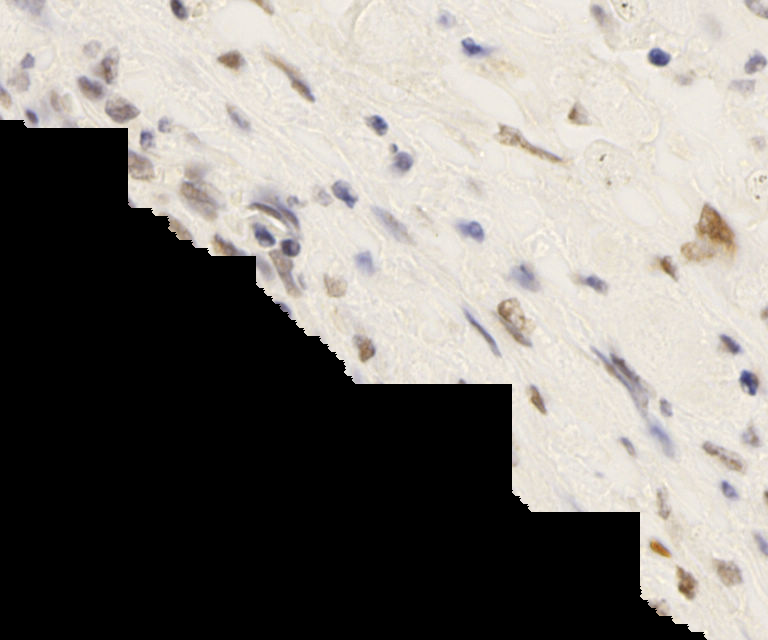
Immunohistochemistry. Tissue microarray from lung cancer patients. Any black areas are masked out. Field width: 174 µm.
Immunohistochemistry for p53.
{"tissue": "stroma"}